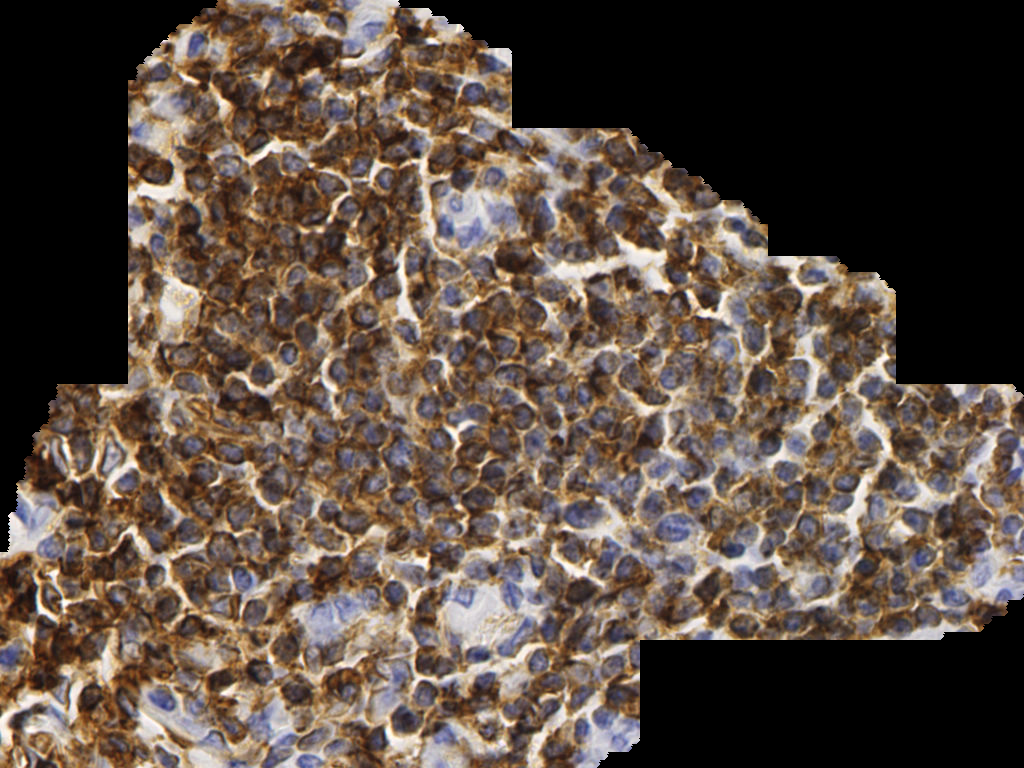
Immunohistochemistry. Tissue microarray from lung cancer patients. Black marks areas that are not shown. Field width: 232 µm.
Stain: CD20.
Immune cells.